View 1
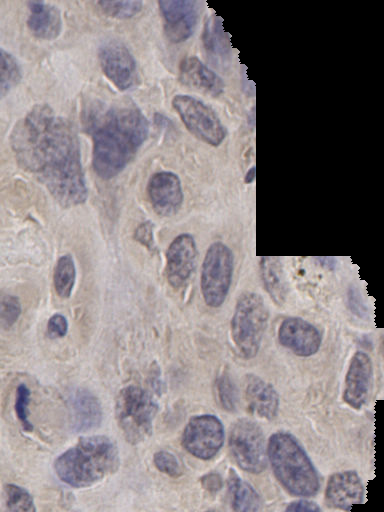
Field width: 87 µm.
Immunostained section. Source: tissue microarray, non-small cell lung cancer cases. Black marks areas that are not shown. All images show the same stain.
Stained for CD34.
Tumor.
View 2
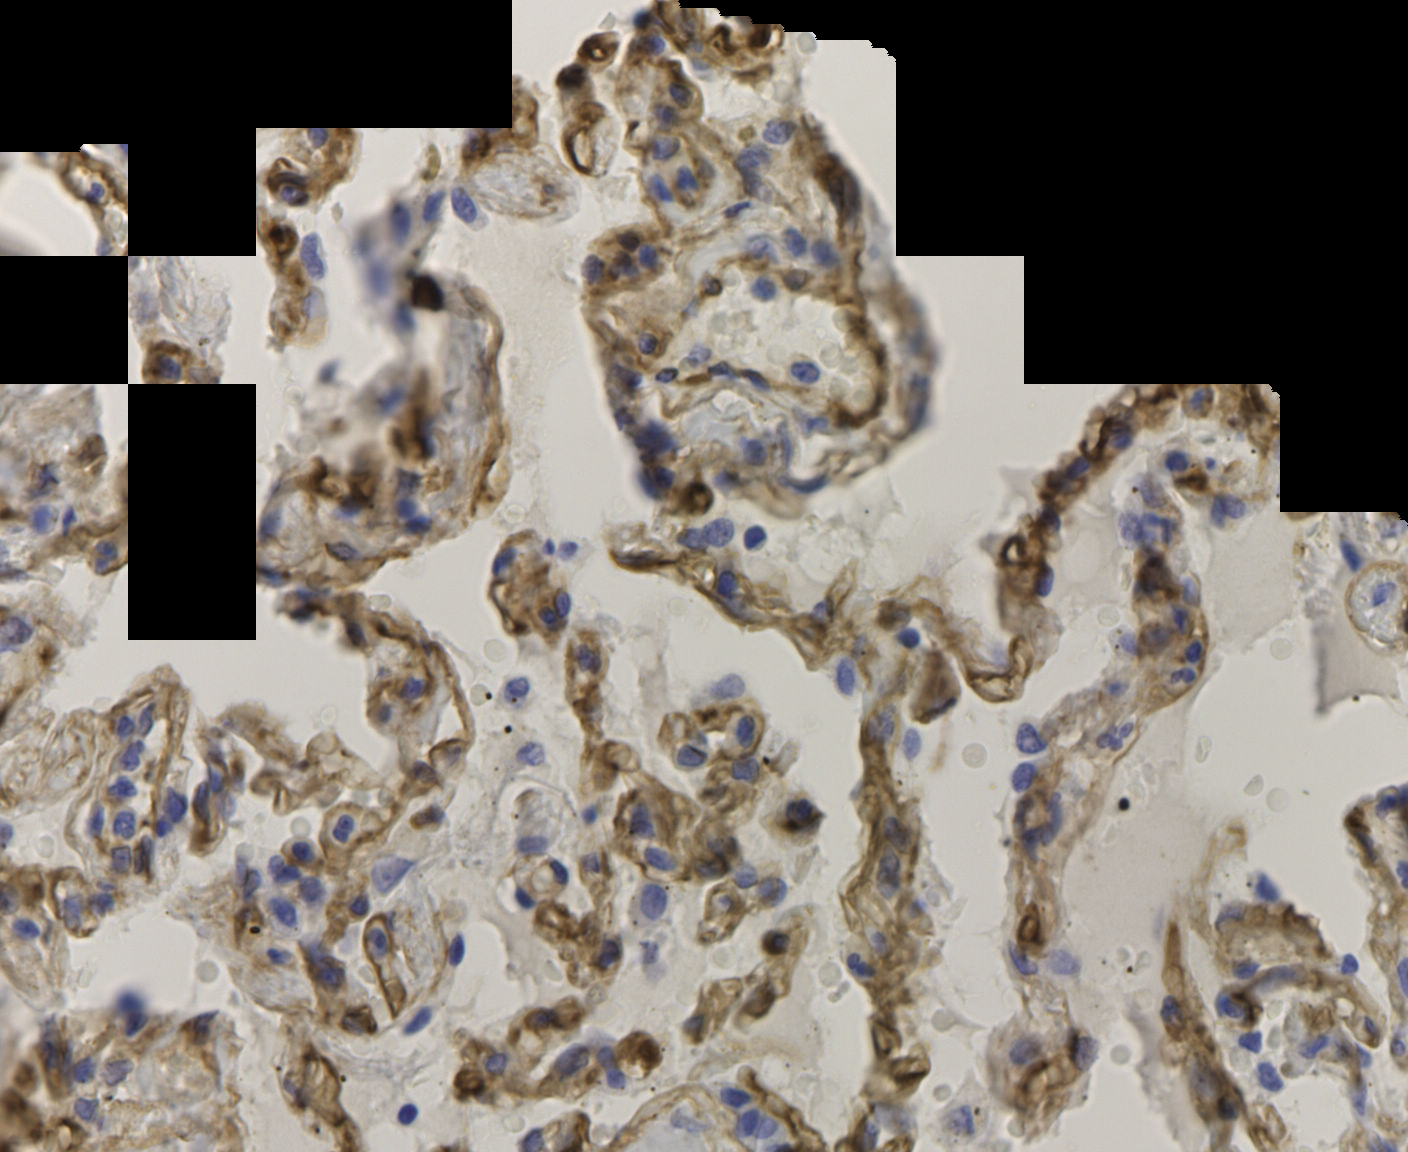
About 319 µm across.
Tissue type: alveoli.